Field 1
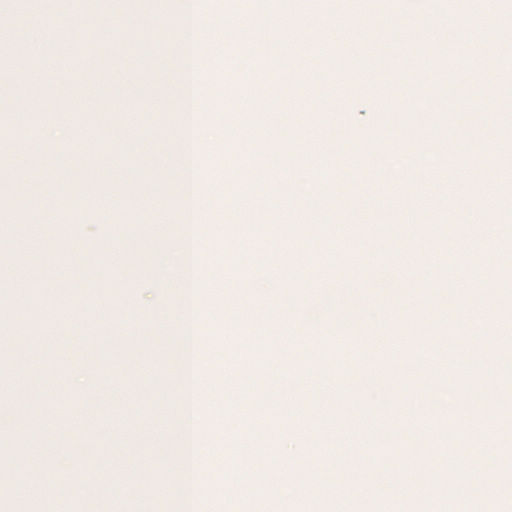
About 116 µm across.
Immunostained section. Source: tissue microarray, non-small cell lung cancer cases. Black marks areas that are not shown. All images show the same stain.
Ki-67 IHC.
Tissue type: background.
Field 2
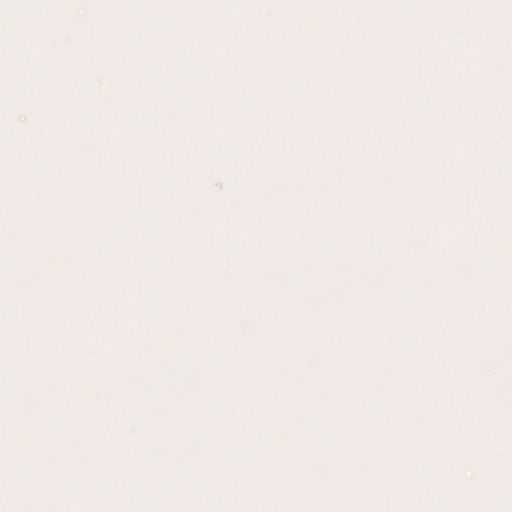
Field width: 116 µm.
Background.